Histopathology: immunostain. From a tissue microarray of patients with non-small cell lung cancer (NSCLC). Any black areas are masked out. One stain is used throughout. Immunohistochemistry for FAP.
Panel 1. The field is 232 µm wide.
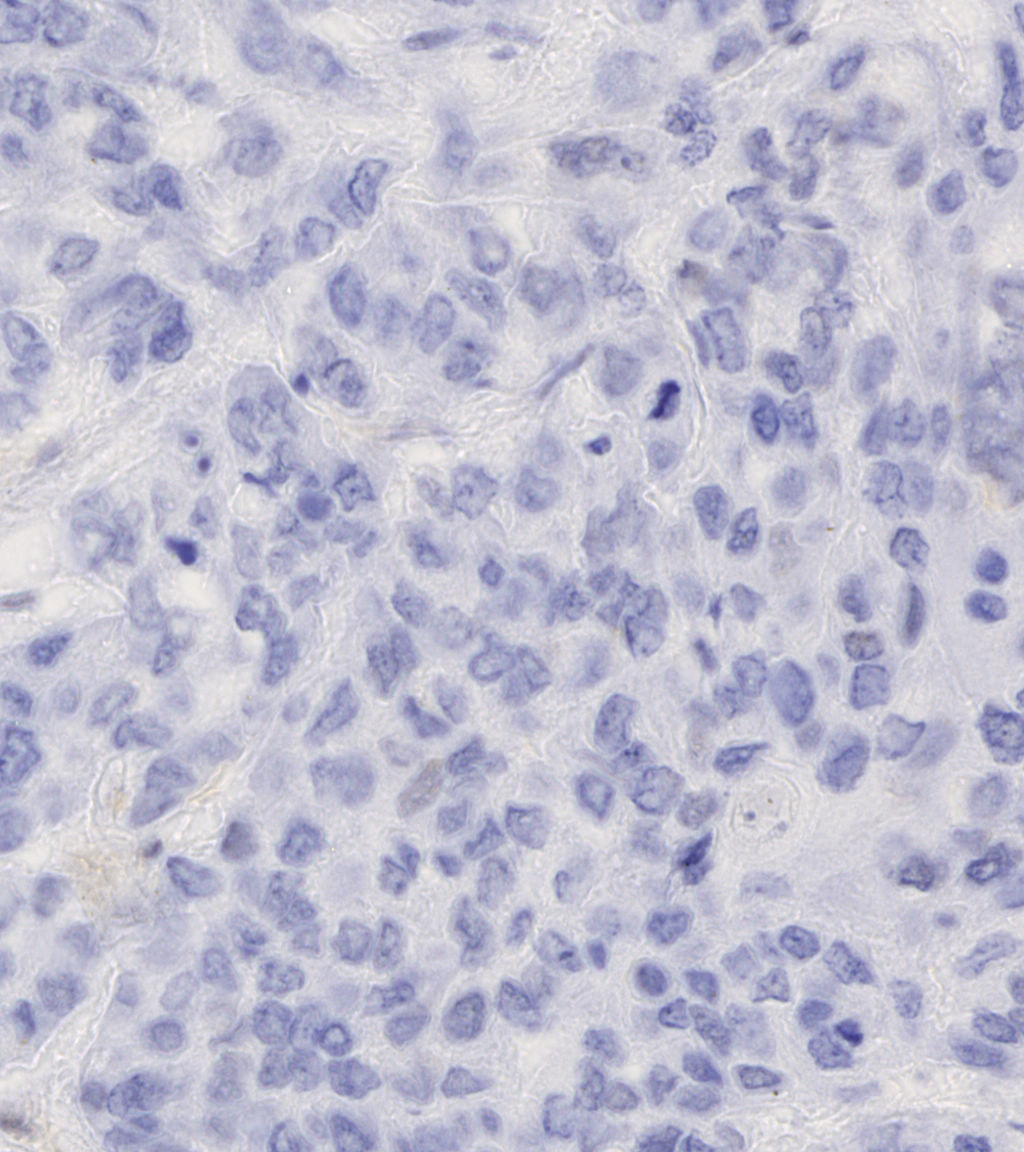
Tissue: tumor
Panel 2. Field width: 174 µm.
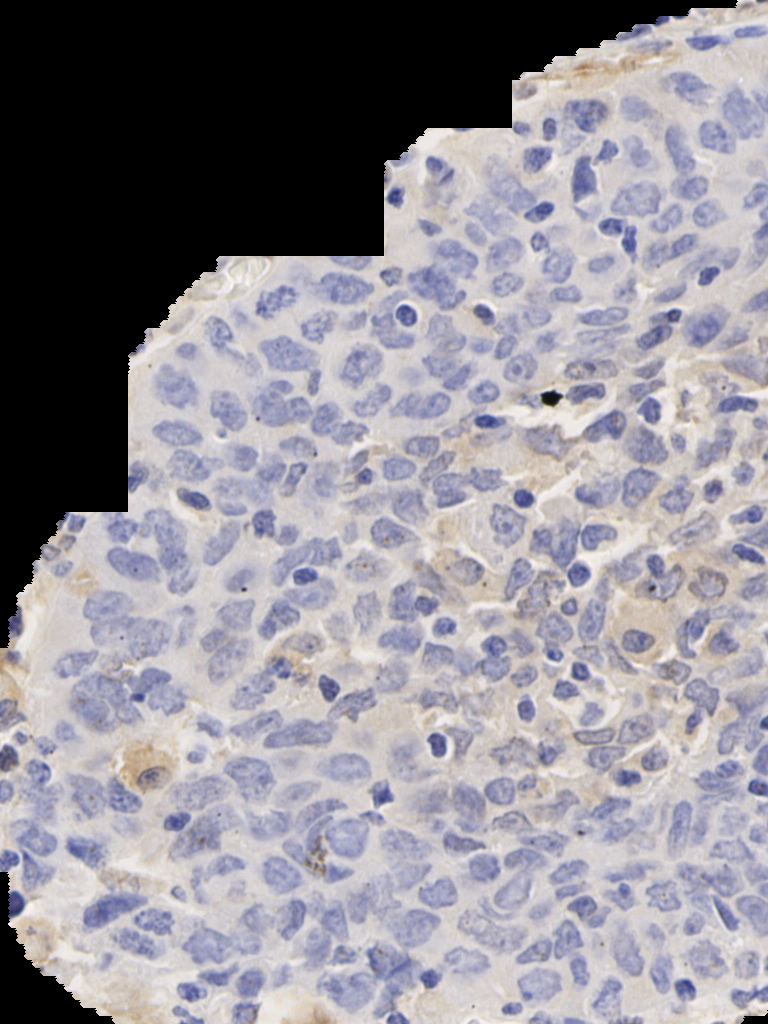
Tissue: tumor